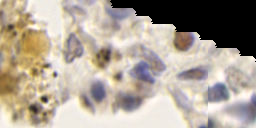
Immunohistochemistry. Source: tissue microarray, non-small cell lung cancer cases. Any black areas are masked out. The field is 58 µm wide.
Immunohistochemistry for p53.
Predominantly alveolar tissue.